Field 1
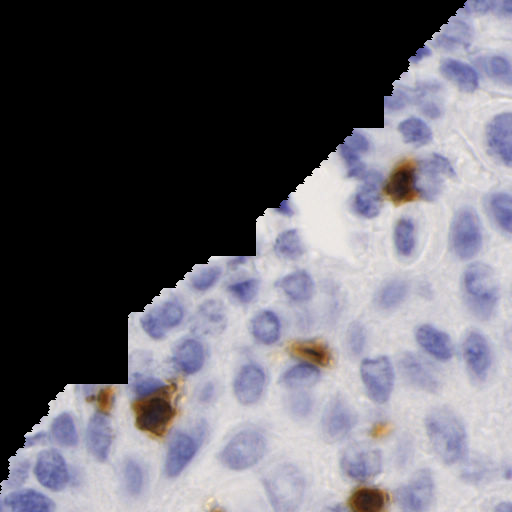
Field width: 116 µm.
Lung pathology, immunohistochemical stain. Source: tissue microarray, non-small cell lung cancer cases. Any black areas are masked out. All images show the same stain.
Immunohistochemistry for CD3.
This field shows tumor.
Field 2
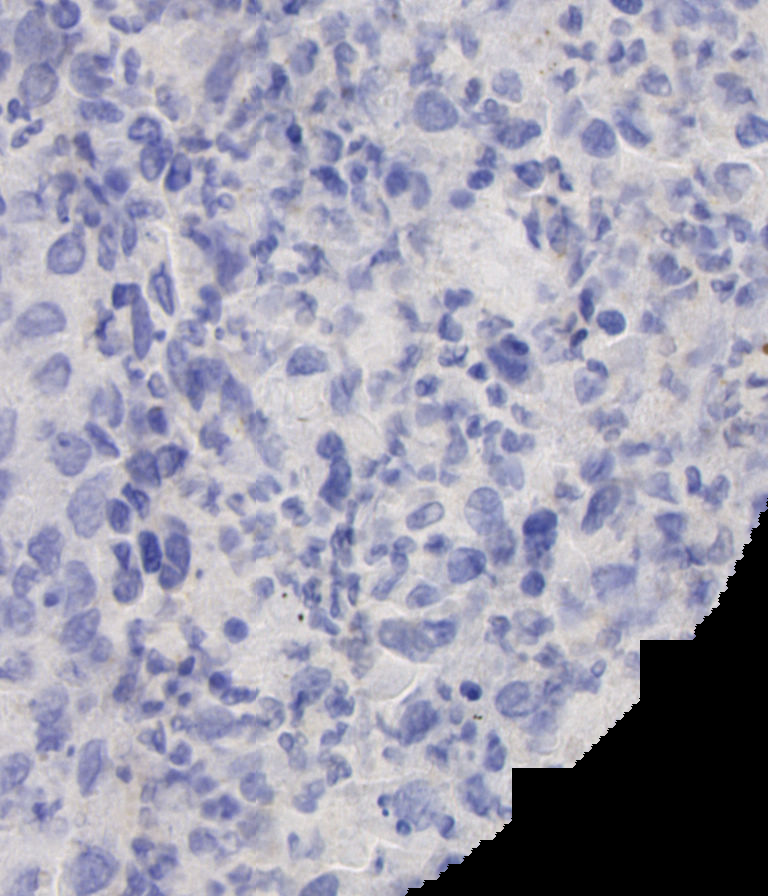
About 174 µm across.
The region was marked as tumor.
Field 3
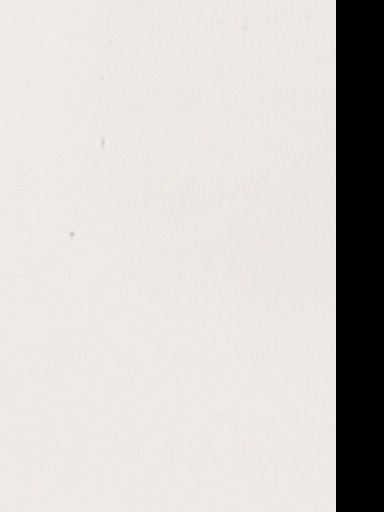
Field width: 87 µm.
Tissue type: background.